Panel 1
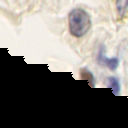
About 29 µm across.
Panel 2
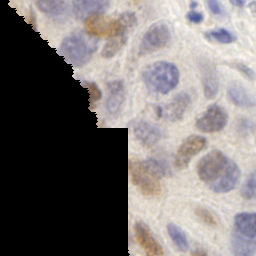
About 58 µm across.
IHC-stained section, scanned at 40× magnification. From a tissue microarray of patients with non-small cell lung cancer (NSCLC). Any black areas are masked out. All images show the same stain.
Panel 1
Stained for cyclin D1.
{"tissue": "alveoli"}
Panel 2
{"tissue": "tumor"}